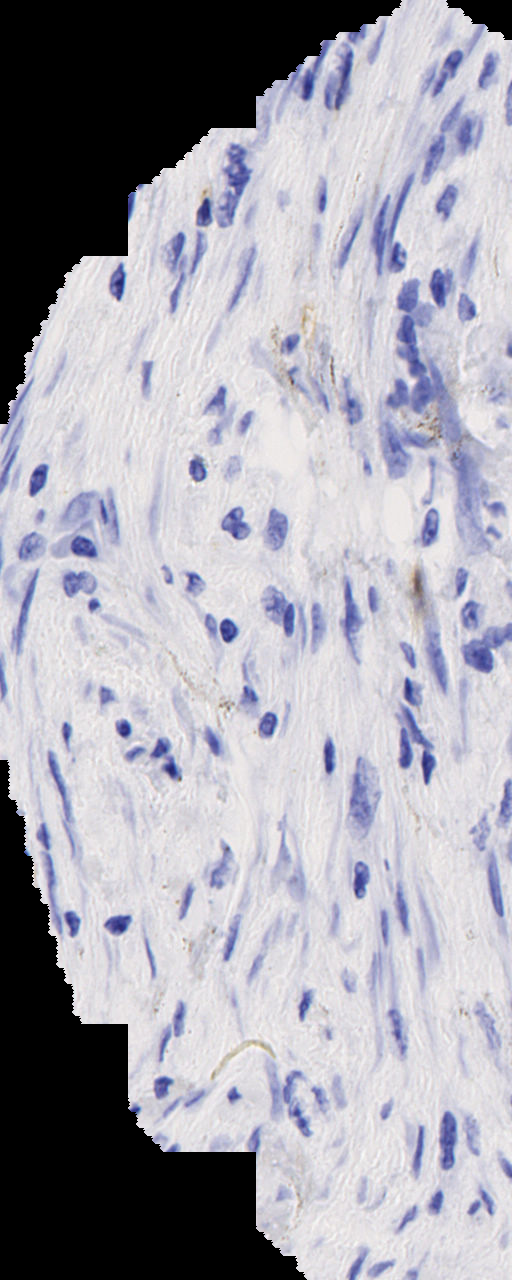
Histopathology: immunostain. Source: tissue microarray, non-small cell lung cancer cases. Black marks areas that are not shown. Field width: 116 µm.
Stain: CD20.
The region was marked as stromal tissue.